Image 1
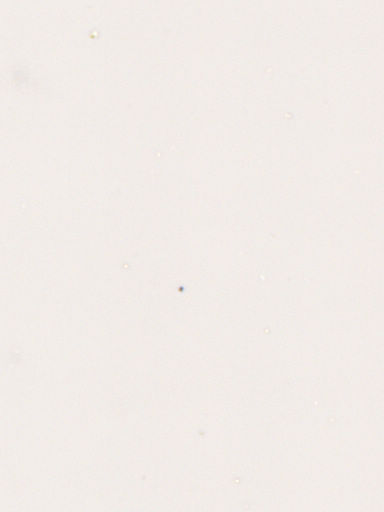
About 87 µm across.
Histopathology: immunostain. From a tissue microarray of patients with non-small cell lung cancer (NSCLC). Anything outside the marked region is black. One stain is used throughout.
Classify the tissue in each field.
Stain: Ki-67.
Background.
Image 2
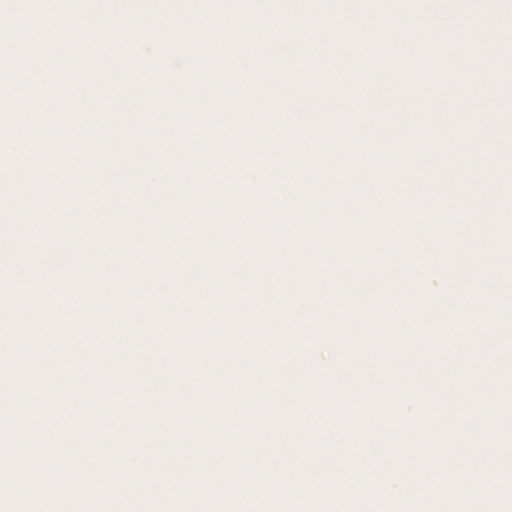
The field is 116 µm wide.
Background.